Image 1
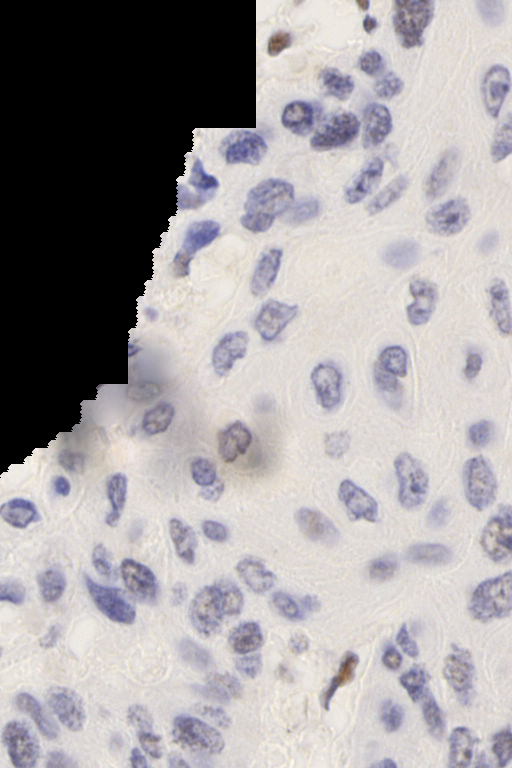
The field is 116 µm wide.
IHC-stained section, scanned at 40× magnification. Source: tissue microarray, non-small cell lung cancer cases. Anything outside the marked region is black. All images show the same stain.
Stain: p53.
Tumor tissue.
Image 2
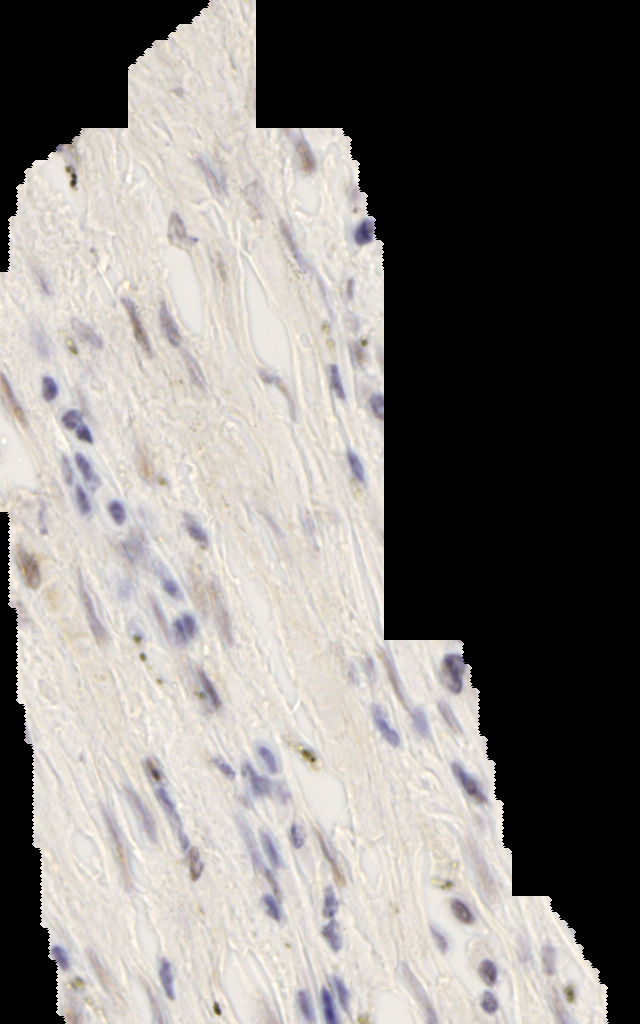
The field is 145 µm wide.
The field consists mainly of stromal tissue.
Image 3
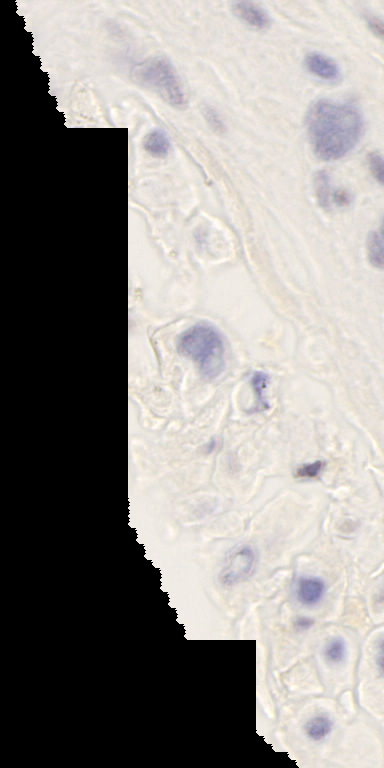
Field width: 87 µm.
Tumor tissue.